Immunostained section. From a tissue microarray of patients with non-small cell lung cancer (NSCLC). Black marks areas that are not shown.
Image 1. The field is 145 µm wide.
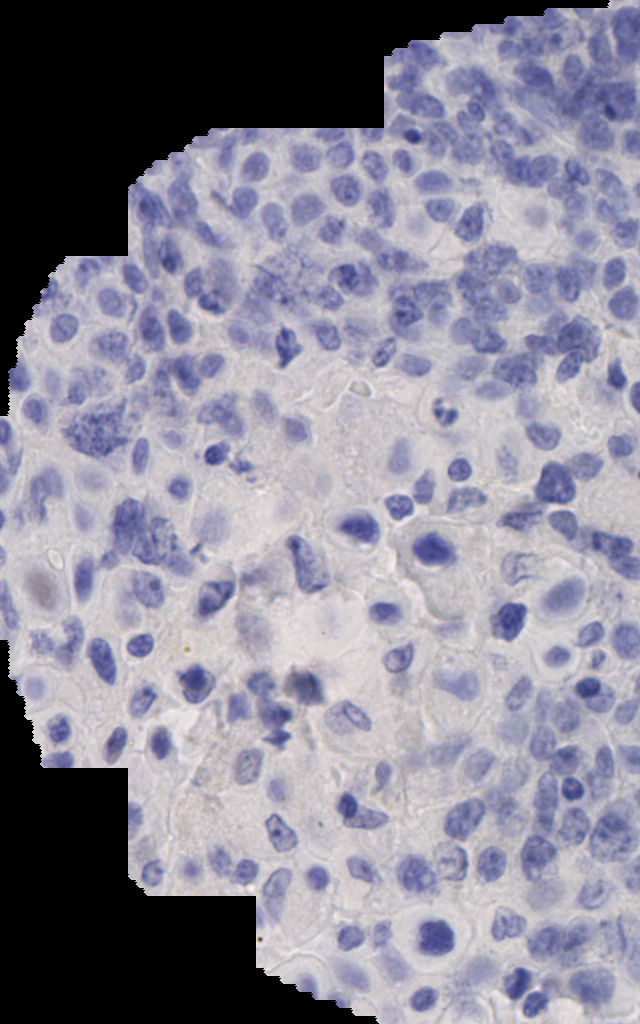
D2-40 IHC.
{"tissue": "tumor"}
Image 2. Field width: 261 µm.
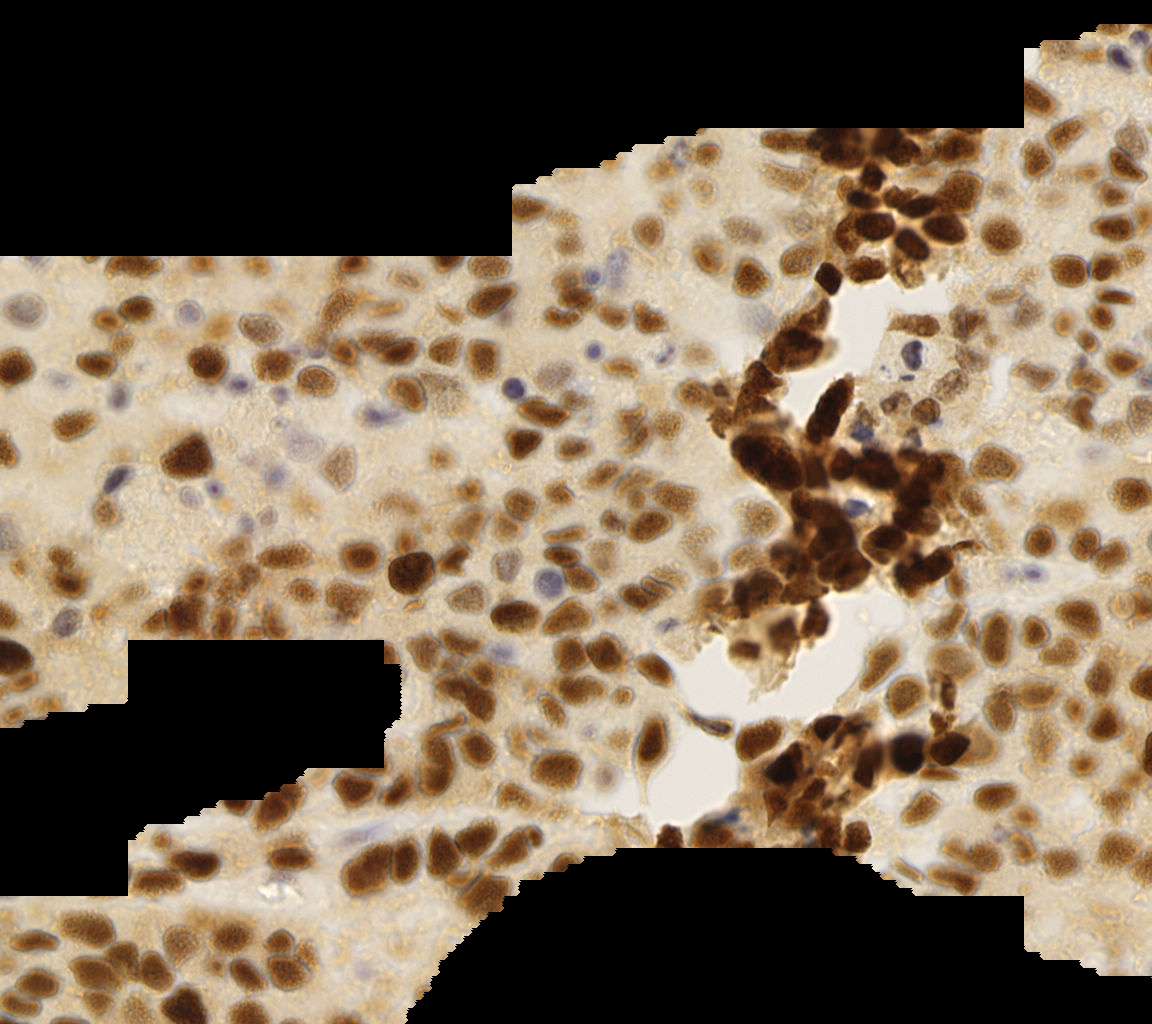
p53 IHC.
{"tissue": "tumor"}